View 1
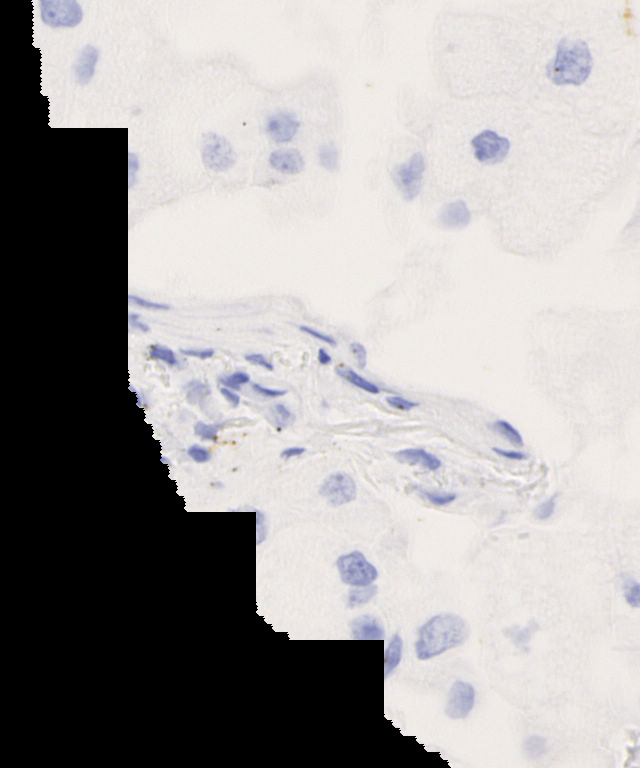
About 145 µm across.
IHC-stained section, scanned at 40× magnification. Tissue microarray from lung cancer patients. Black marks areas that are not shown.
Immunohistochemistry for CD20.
Tissue type: tumor cells.
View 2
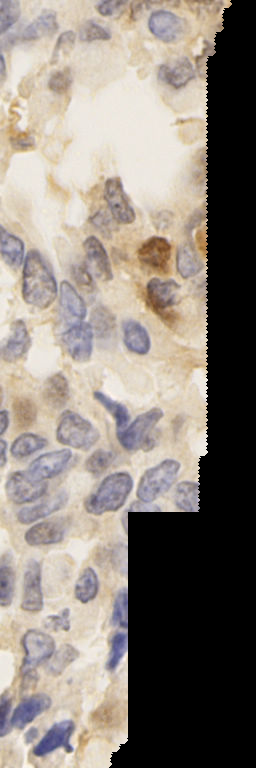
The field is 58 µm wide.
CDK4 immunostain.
The region was marked as tumor cells.